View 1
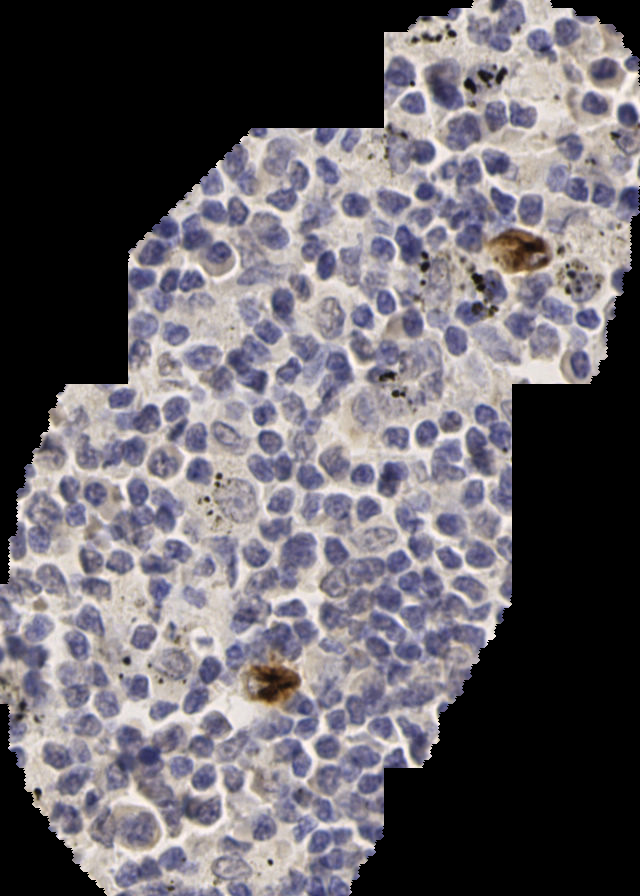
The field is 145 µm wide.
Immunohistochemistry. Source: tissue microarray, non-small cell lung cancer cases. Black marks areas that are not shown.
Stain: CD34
Tissue: immune cells
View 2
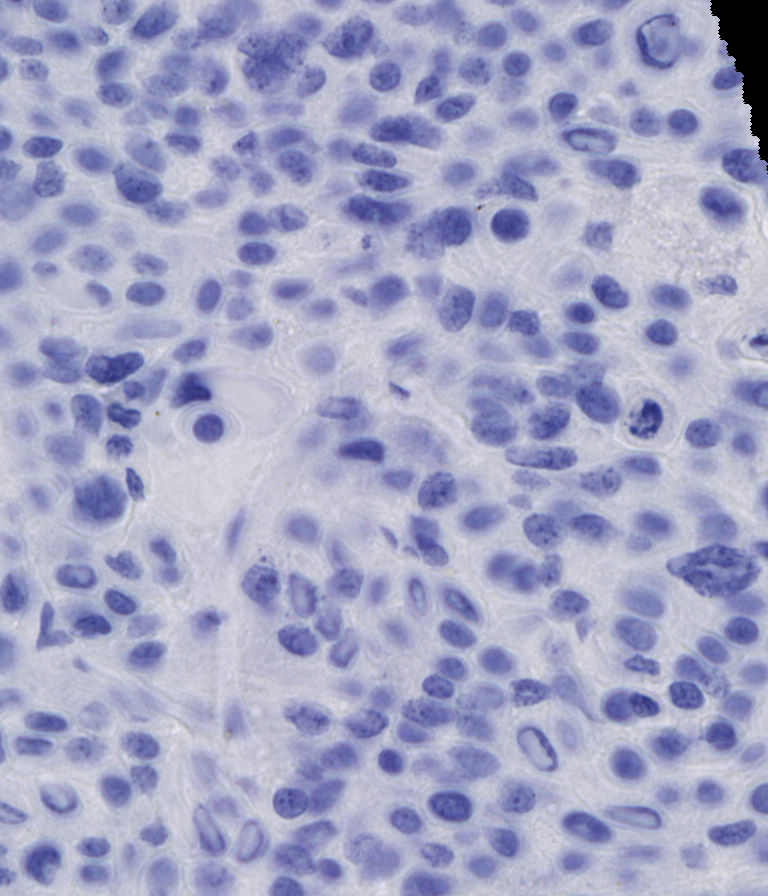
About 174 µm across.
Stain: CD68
Tissue: tumor